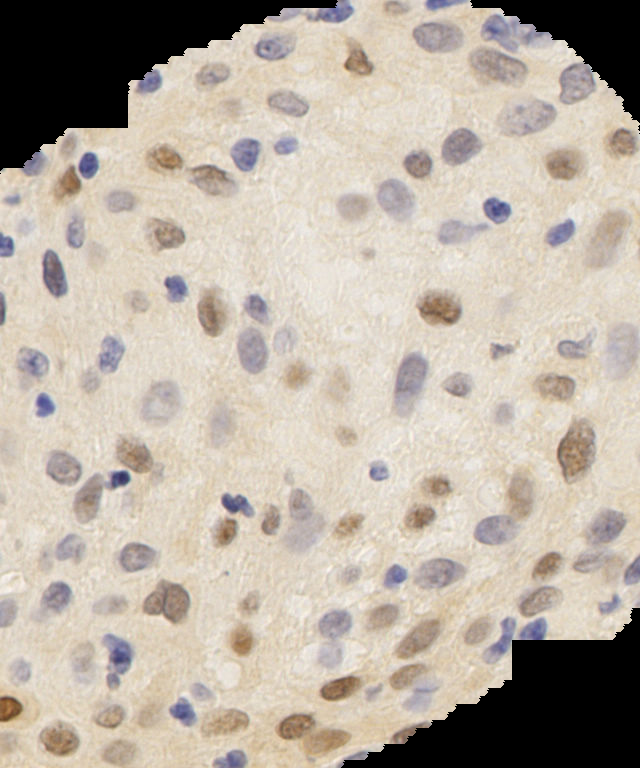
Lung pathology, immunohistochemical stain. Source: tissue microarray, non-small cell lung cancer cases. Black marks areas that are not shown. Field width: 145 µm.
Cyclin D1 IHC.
{"tissue": "tumor"}